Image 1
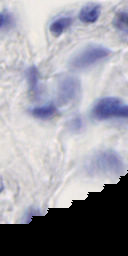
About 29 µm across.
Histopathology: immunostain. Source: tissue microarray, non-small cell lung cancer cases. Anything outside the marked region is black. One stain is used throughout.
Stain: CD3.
Alveoli.
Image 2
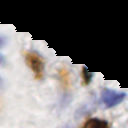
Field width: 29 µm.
Tissue type: alveoli.
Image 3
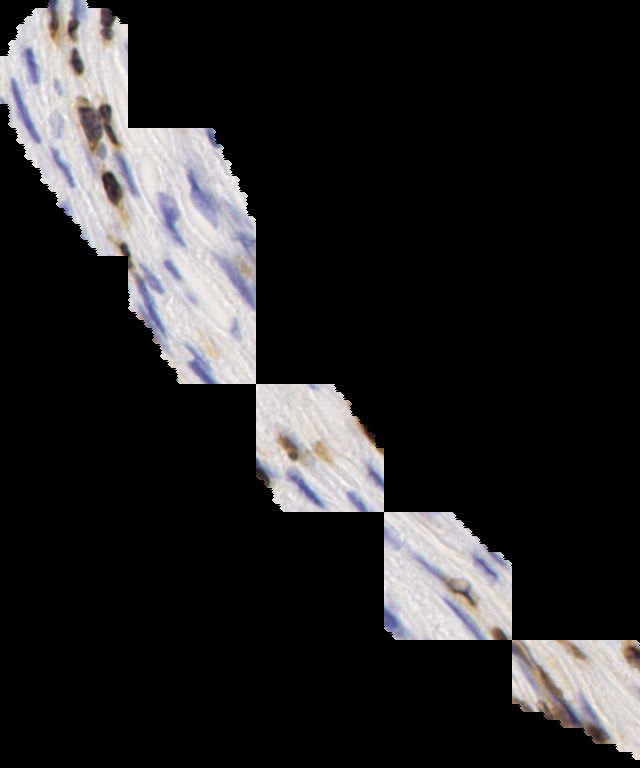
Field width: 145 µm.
Tissue type: stroma.
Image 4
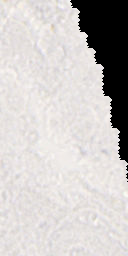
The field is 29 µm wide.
Necrosis.